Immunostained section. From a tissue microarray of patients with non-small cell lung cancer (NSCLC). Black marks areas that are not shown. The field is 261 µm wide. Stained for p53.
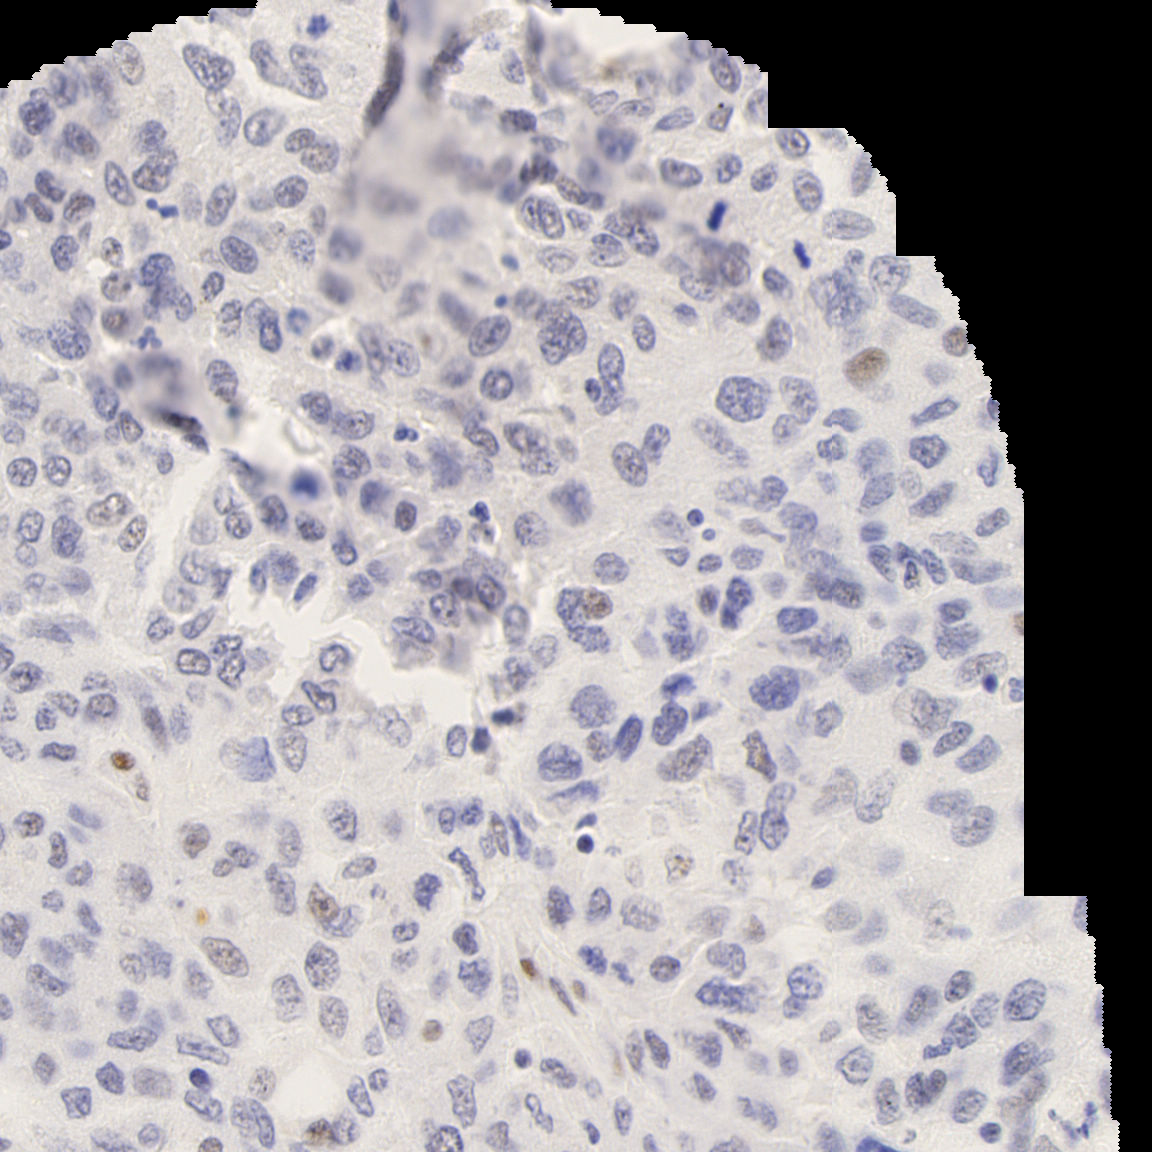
The field consists mainly of tumor.